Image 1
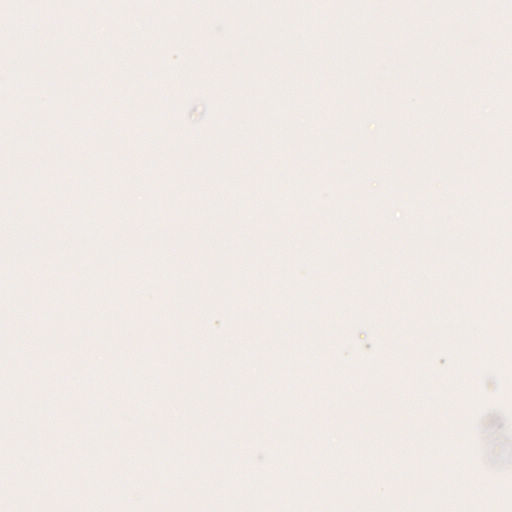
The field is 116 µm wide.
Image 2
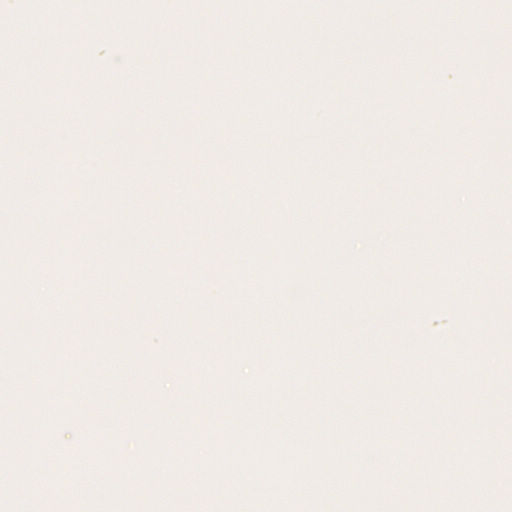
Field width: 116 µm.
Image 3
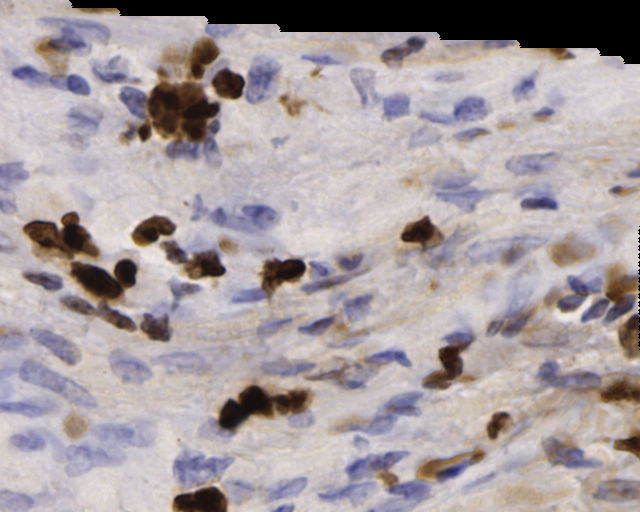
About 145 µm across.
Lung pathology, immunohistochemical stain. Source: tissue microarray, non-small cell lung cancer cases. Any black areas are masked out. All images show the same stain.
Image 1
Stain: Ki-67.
Tissue type: background.
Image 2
Tissue type: background.
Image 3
The region was marked as stromal tissue.